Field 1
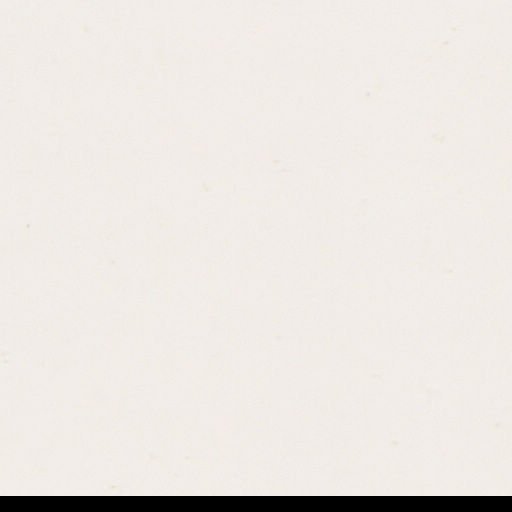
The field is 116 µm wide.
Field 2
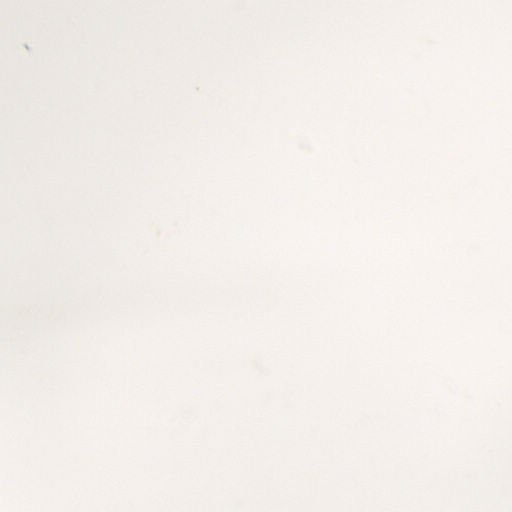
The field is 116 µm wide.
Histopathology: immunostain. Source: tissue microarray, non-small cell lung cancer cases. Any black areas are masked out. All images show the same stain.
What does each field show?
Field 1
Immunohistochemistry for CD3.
Background.
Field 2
Background.